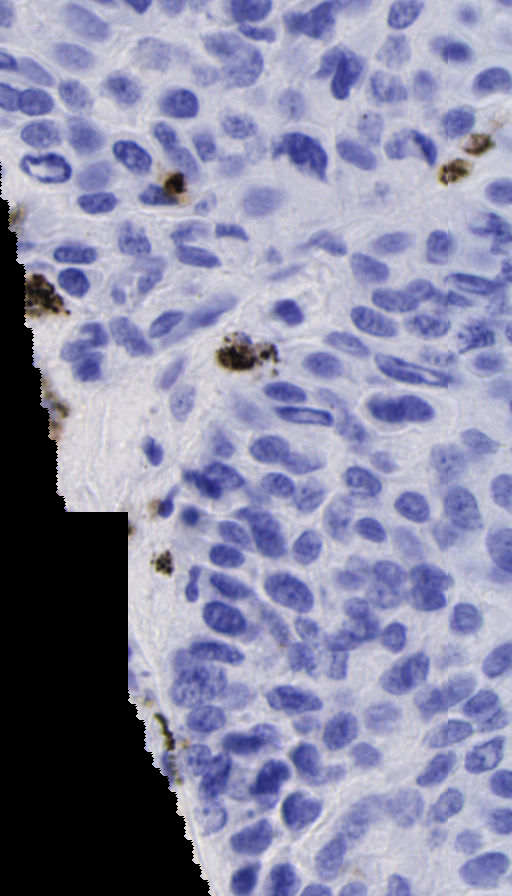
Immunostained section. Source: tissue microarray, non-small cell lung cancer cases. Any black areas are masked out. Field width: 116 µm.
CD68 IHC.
The field consists mainly of tumor tissue.